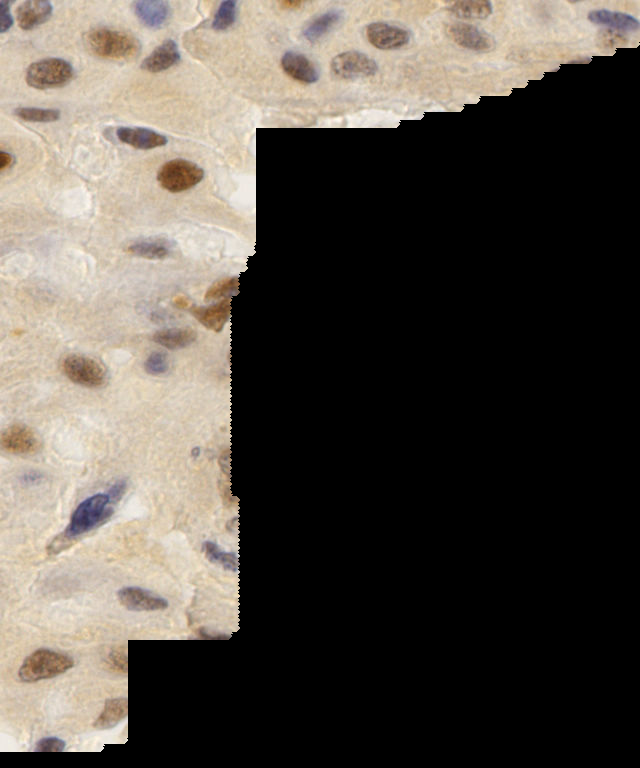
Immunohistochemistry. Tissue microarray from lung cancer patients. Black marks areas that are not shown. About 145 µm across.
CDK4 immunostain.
Tissue type: tumor tissue.